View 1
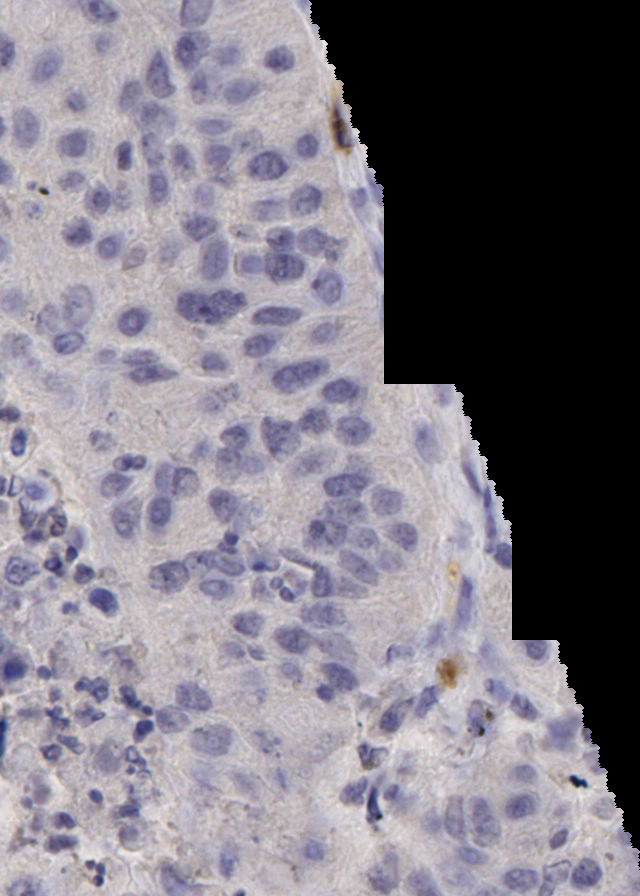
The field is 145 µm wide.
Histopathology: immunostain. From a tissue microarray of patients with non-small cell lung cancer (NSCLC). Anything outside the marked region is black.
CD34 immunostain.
Predominantly tumor cells.
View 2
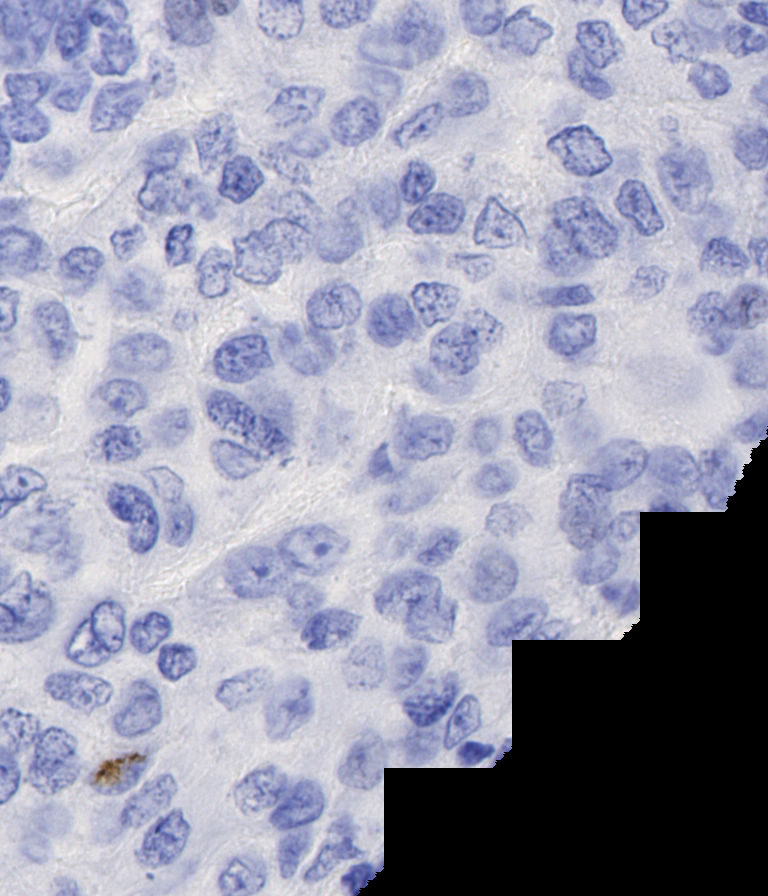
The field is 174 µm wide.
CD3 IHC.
Predominantly tumor cells.
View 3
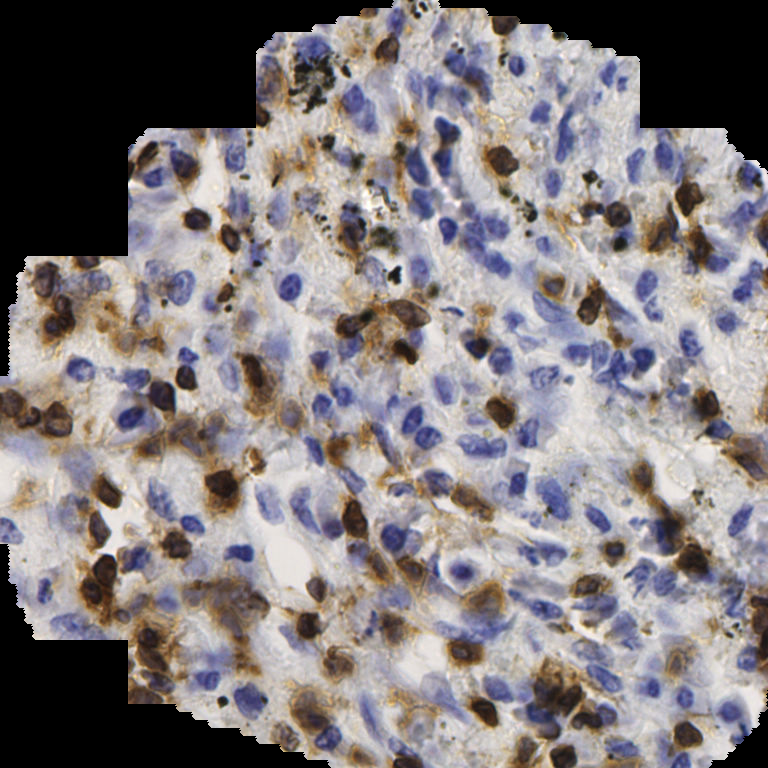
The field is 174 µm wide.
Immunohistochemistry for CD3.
This field shows immune cells.
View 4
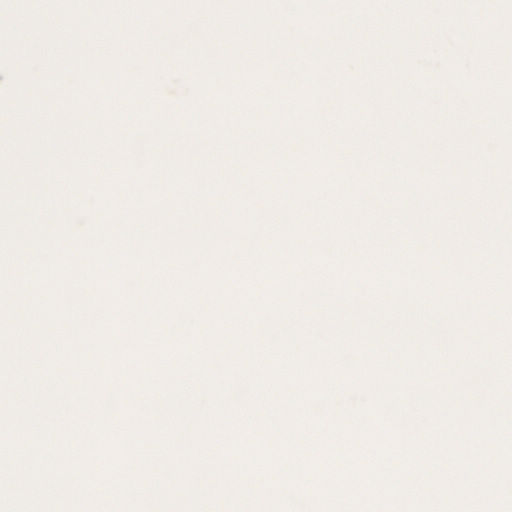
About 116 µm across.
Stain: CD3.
Labeled "background".